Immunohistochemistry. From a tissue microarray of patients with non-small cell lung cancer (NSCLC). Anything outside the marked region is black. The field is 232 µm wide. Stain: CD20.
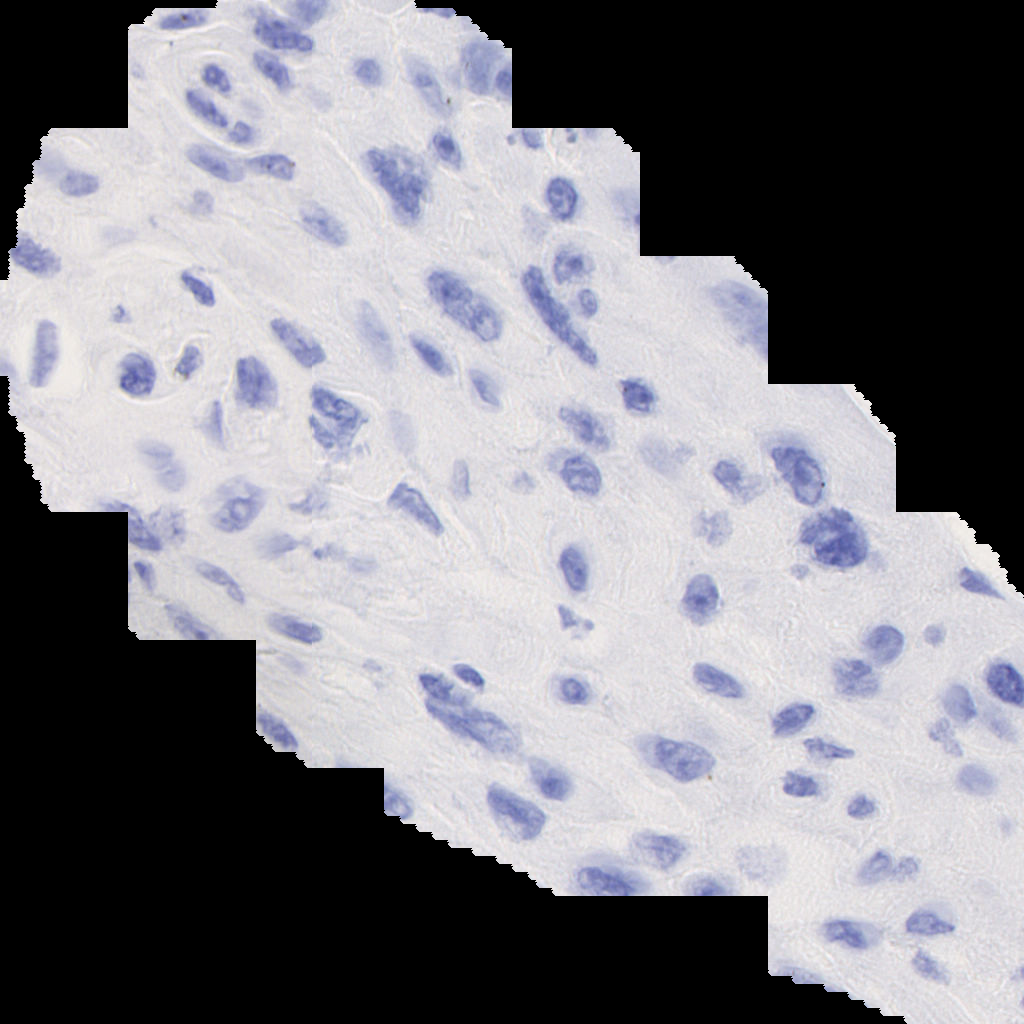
The region was marked as tumor.